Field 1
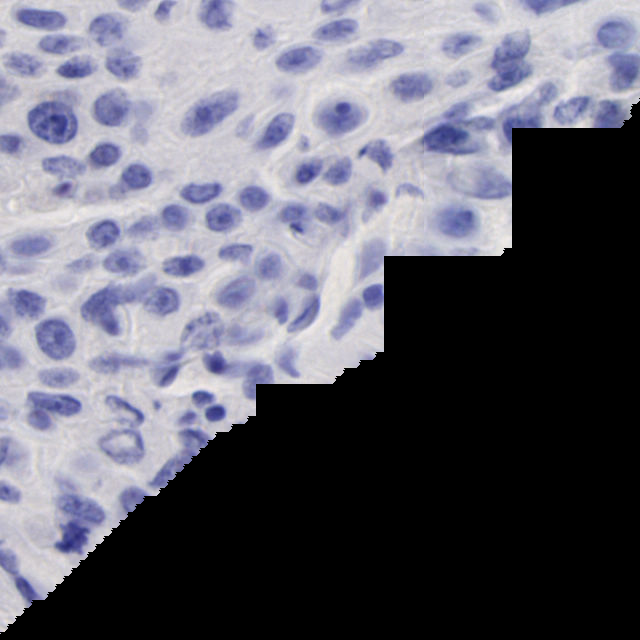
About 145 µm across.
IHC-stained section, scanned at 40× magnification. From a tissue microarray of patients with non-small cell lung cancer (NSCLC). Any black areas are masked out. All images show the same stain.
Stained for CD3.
Tissue type: tumor cells.
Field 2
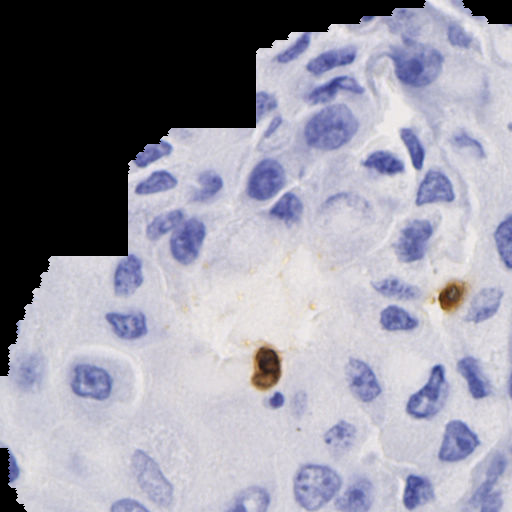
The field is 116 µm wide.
Tissue type: tumor cells.
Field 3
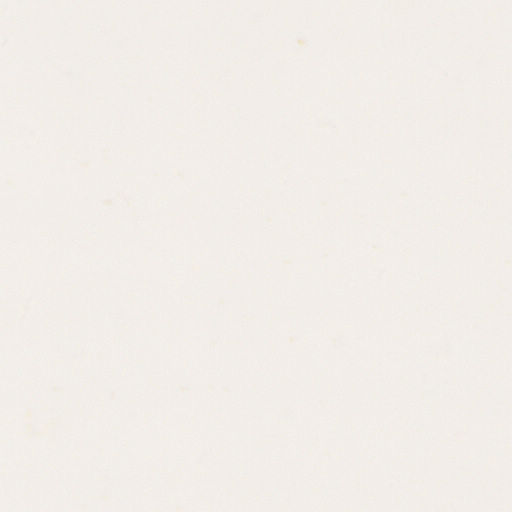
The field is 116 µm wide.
Labeled "background".